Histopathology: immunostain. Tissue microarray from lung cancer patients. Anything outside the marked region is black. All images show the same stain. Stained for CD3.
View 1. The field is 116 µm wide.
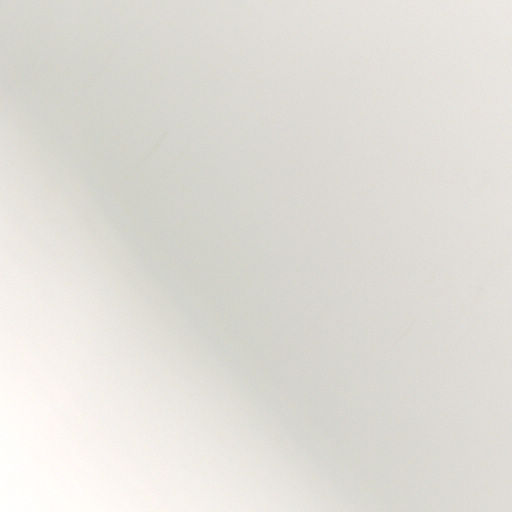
Labeled "background".
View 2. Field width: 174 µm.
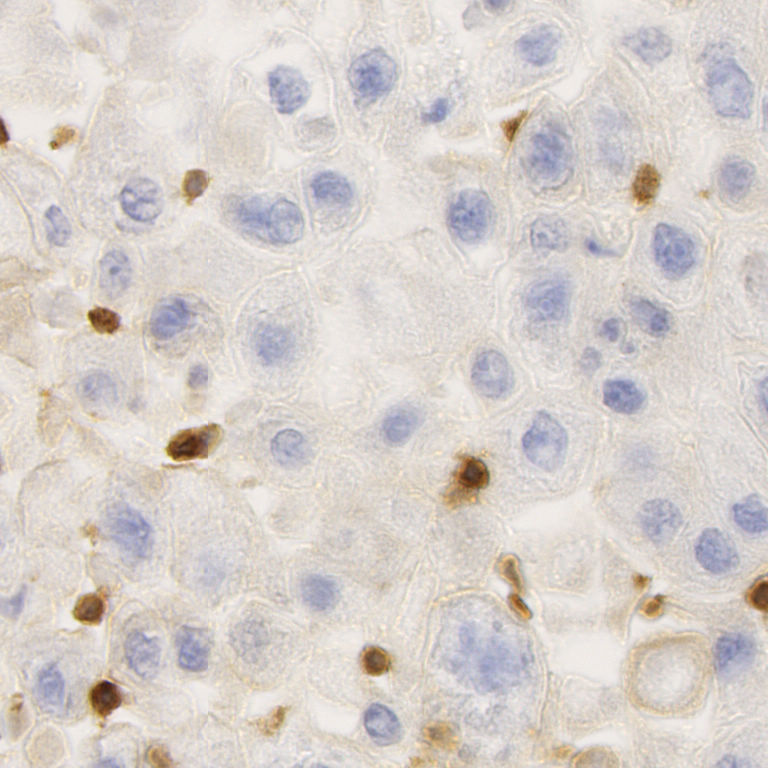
Tissue type: tumor.
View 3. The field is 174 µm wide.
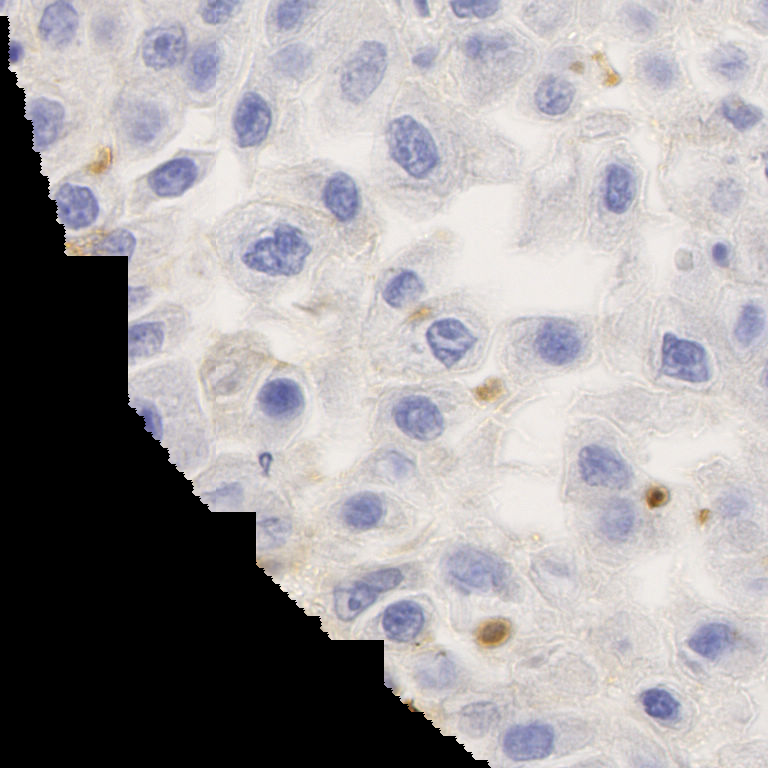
The region was marked as tumor.
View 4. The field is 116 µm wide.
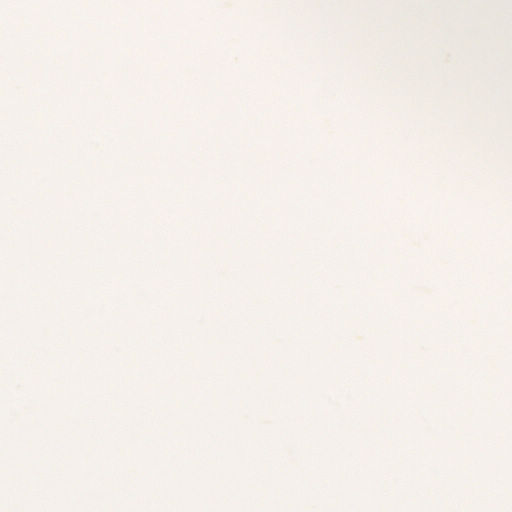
Tissue type: background.